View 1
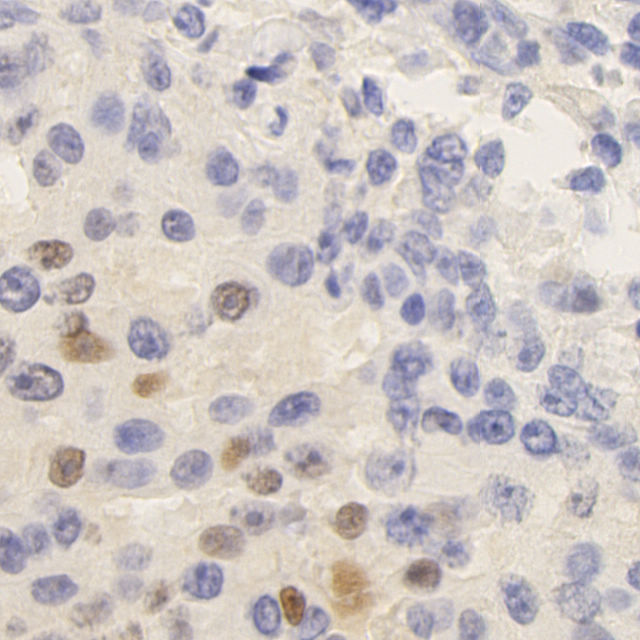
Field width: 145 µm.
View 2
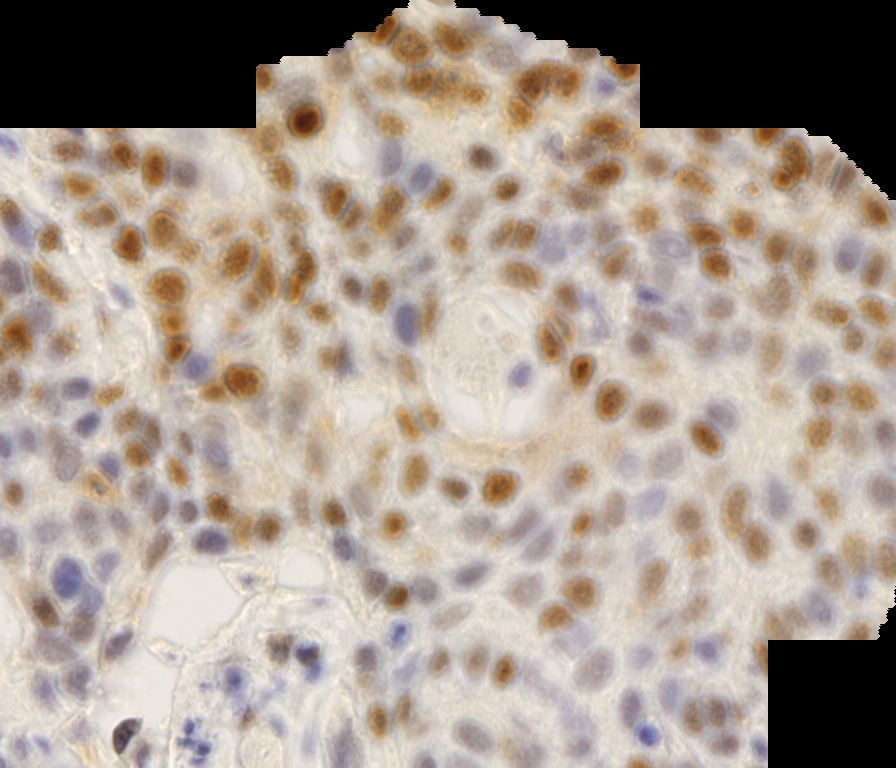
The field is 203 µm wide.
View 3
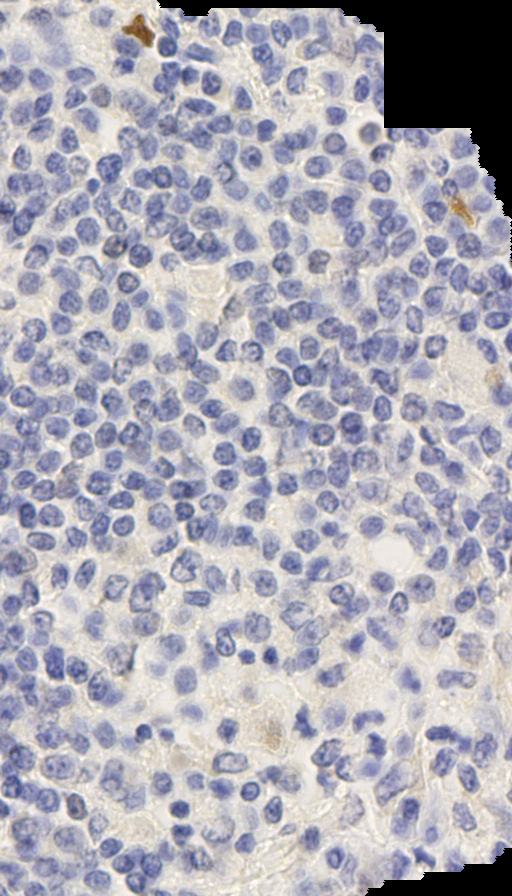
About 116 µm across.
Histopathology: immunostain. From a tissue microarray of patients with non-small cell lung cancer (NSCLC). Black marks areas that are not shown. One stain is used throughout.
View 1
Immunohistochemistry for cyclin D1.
Predominantly tumor cells.
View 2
Tumor cells.
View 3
Immune cells.